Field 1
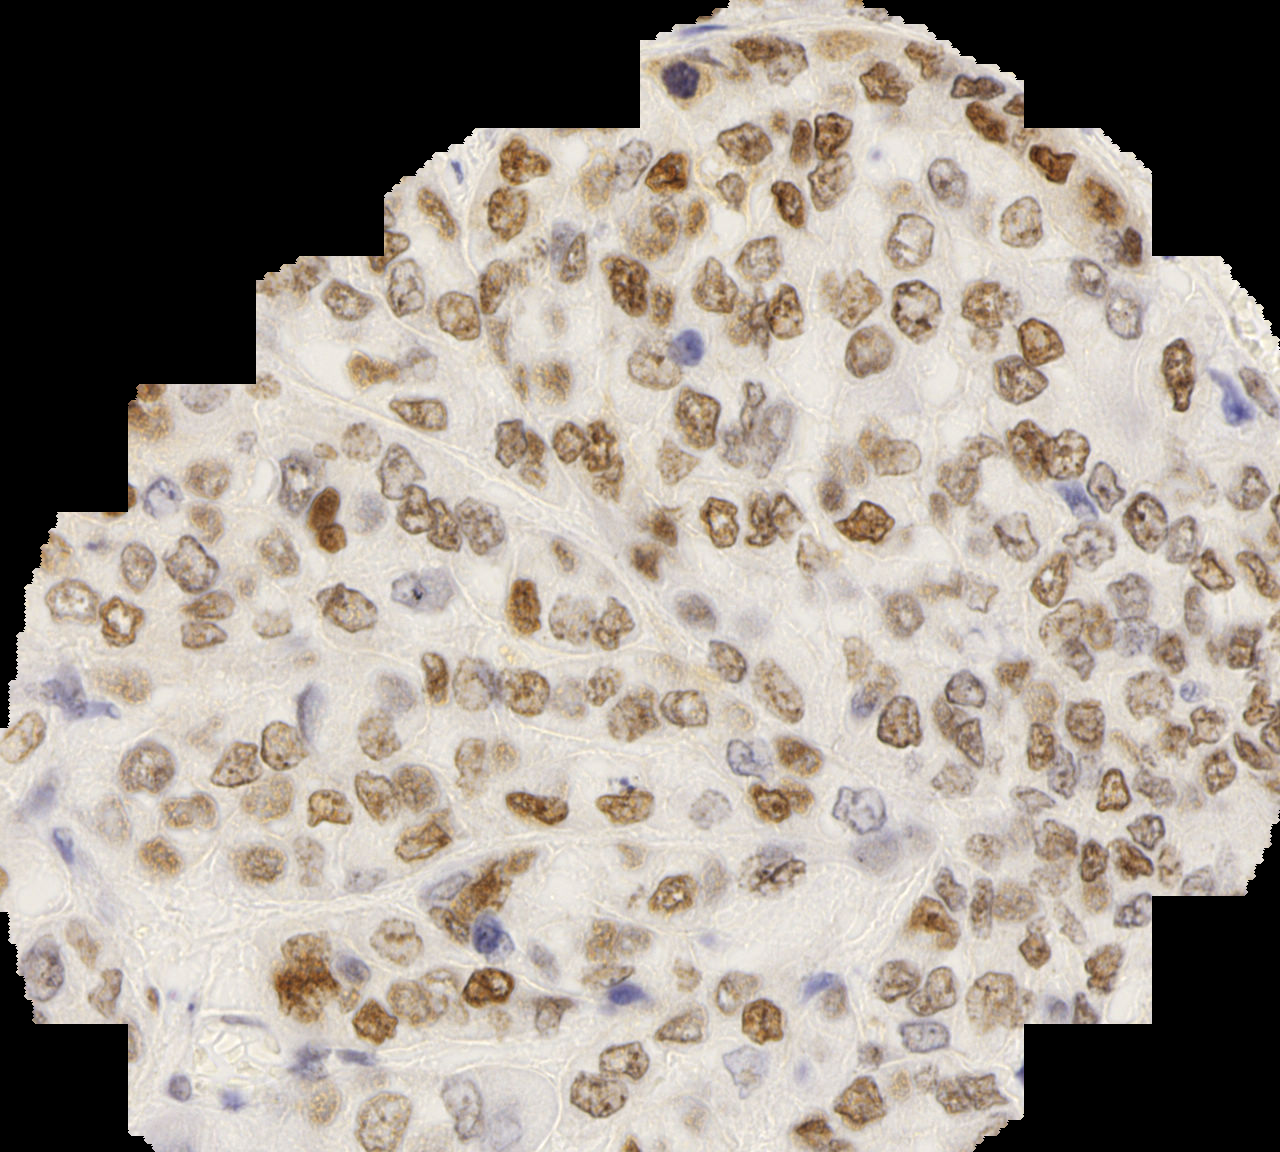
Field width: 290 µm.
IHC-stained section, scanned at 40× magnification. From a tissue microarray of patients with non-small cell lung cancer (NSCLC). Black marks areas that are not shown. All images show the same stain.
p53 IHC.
{"tissue": "tumor"}
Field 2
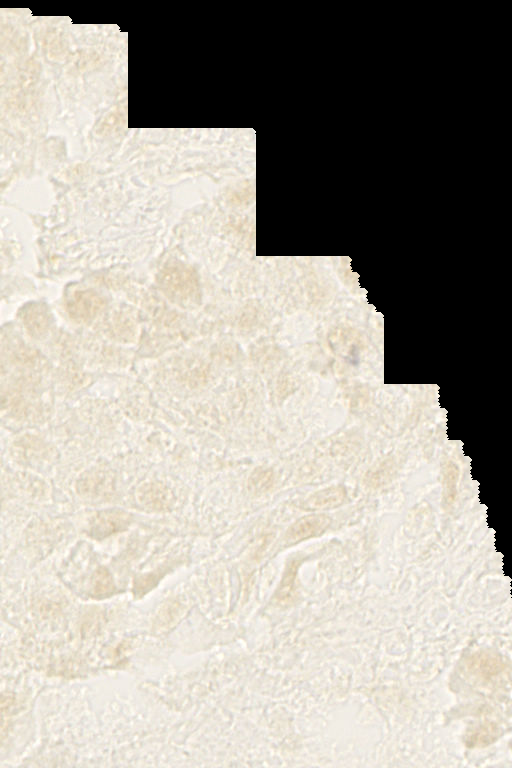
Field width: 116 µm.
{"tissue": "necrosis"}